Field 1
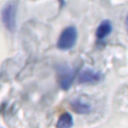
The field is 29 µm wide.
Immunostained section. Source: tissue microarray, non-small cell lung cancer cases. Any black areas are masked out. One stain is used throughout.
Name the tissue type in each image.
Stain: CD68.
Alveolar tissue.
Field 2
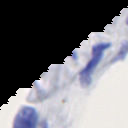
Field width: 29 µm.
Alveolar tissue.
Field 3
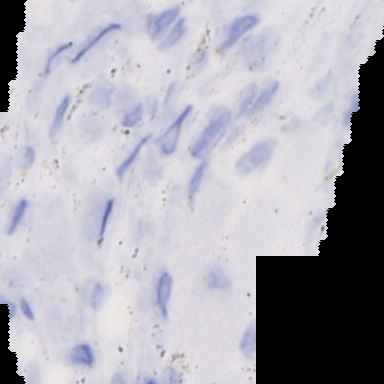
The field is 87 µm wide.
Stromal tissue.